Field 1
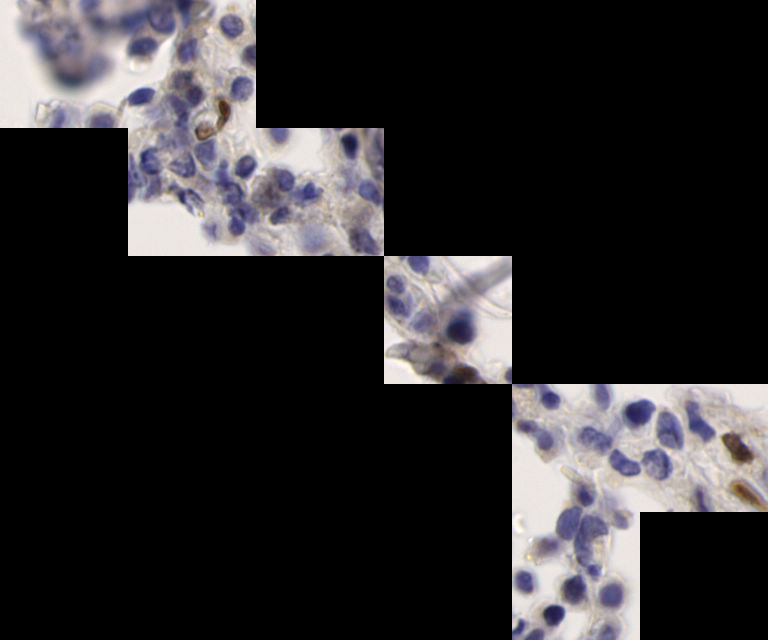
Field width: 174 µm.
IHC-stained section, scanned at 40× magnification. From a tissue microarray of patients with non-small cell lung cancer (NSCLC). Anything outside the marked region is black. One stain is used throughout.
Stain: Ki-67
Tissue: alveoli
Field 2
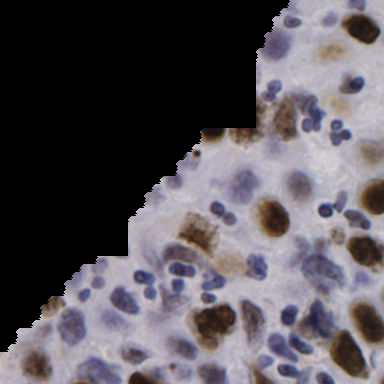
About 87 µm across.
Tissue: tumor
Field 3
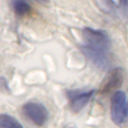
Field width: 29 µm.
Tissue: alveoli